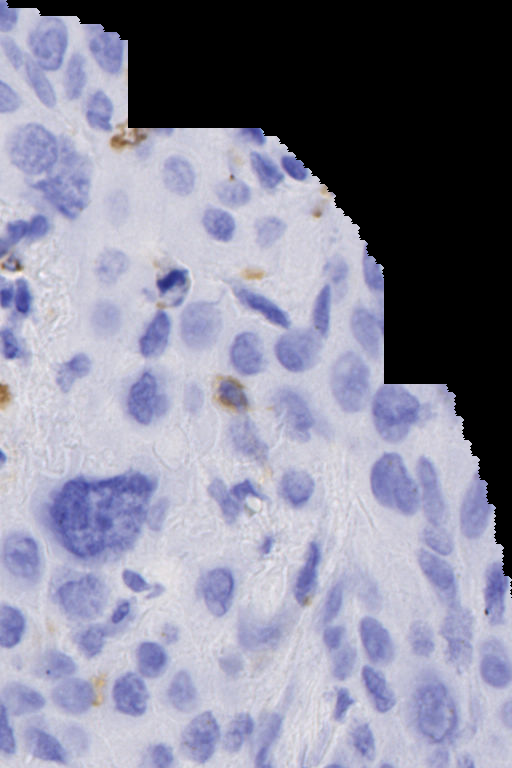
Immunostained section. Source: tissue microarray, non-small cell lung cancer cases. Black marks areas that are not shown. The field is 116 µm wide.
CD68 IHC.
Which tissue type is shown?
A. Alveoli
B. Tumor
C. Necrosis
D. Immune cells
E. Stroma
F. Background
B. Tumor